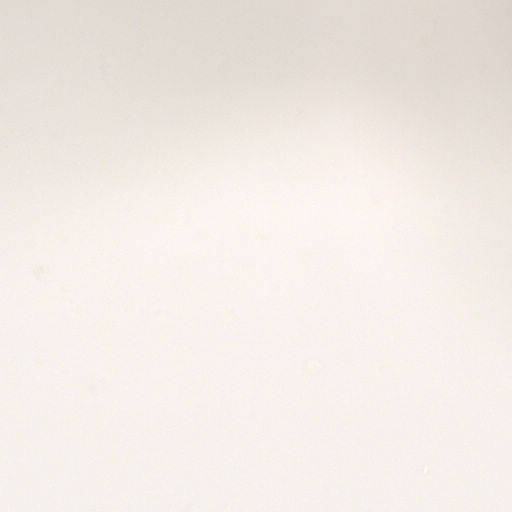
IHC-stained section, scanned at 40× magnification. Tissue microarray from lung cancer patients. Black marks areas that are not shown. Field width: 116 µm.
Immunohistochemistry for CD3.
Labeled "background".